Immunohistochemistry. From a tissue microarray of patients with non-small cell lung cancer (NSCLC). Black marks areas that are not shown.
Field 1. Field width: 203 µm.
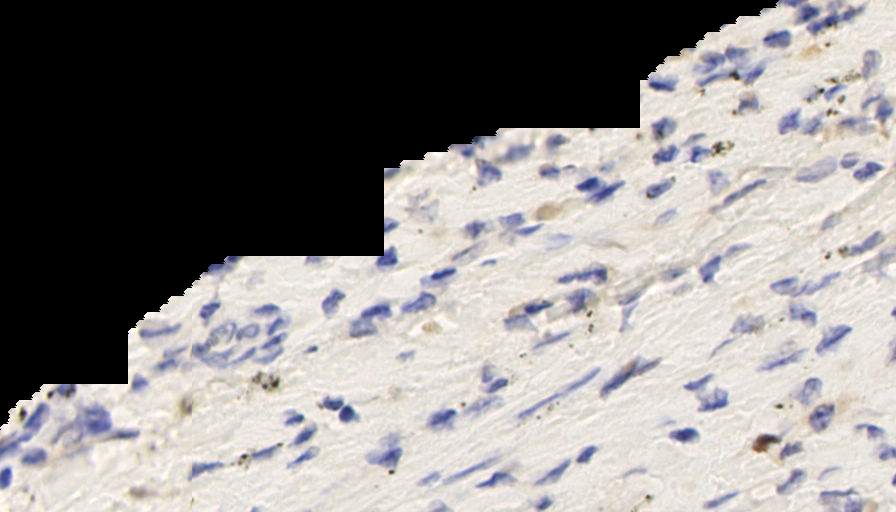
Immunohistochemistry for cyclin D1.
Tissue type: stromal tissue.
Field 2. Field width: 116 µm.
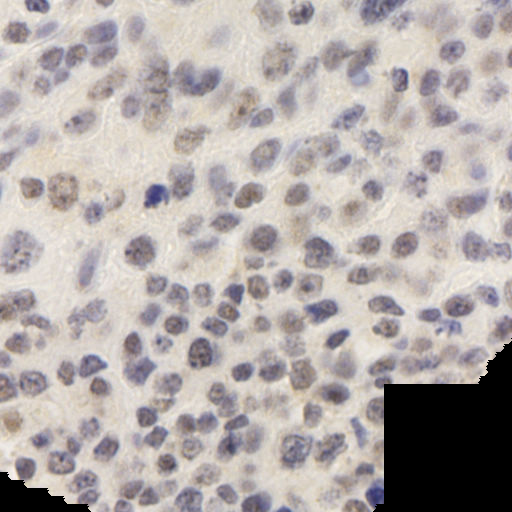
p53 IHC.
The field consists mainly of tumor.
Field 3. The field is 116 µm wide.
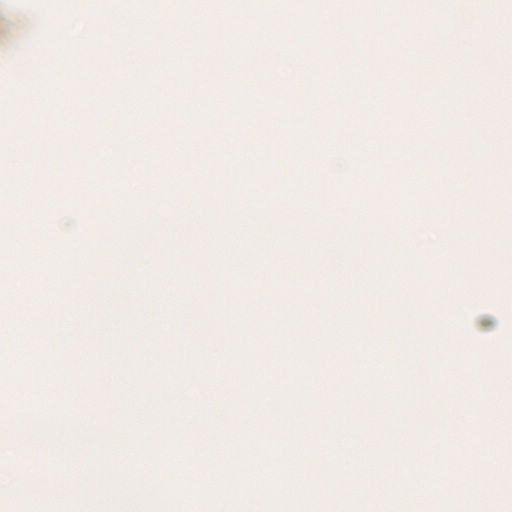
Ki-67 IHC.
Labeled "background".